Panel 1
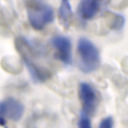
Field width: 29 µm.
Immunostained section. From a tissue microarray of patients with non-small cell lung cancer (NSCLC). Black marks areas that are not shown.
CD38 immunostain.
Tissue type: alveoli.
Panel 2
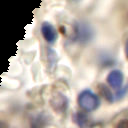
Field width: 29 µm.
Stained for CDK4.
Predominantly alveoli.